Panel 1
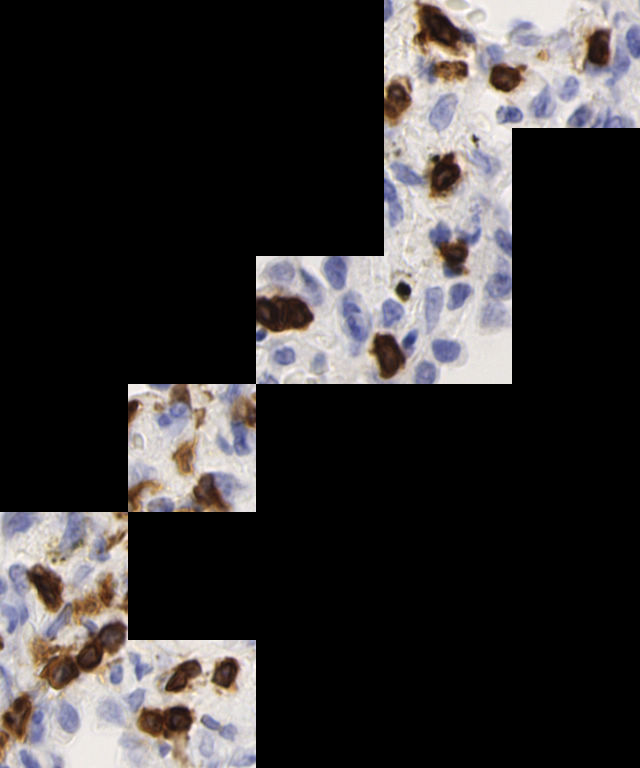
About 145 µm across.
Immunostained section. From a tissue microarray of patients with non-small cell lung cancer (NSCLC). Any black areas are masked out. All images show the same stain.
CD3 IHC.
Alveolar tissue.
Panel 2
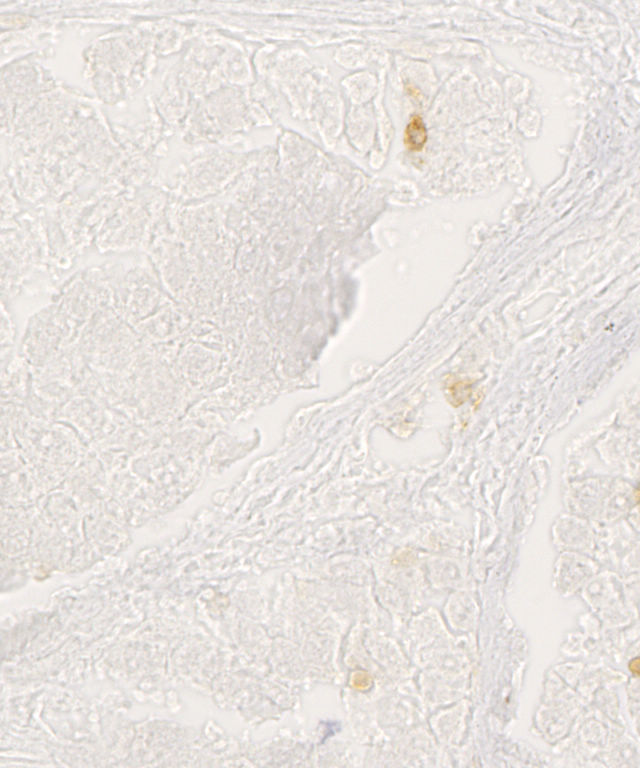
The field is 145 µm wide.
The field consists mainly of necrotic tissue.